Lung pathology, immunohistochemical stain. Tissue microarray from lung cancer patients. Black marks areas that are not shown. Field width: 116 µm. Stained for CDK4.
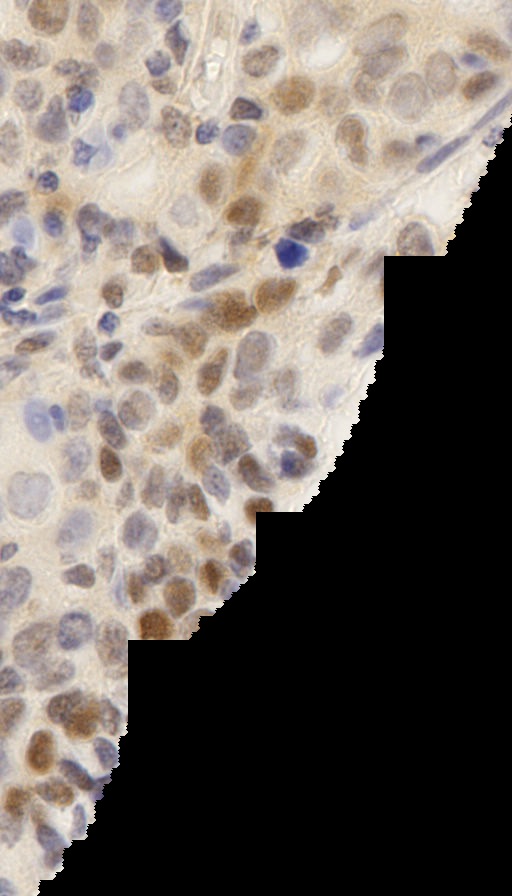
Tumor cells.